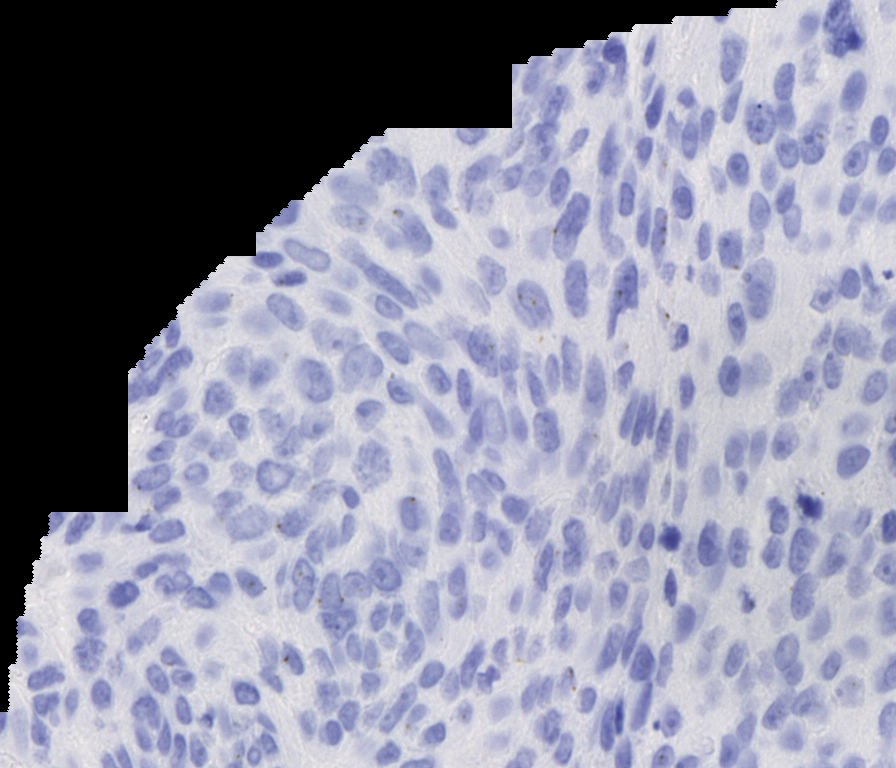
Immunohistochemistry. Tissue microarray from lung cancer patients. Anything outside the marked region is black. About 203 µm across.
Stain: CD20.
Tissue type: tumor.